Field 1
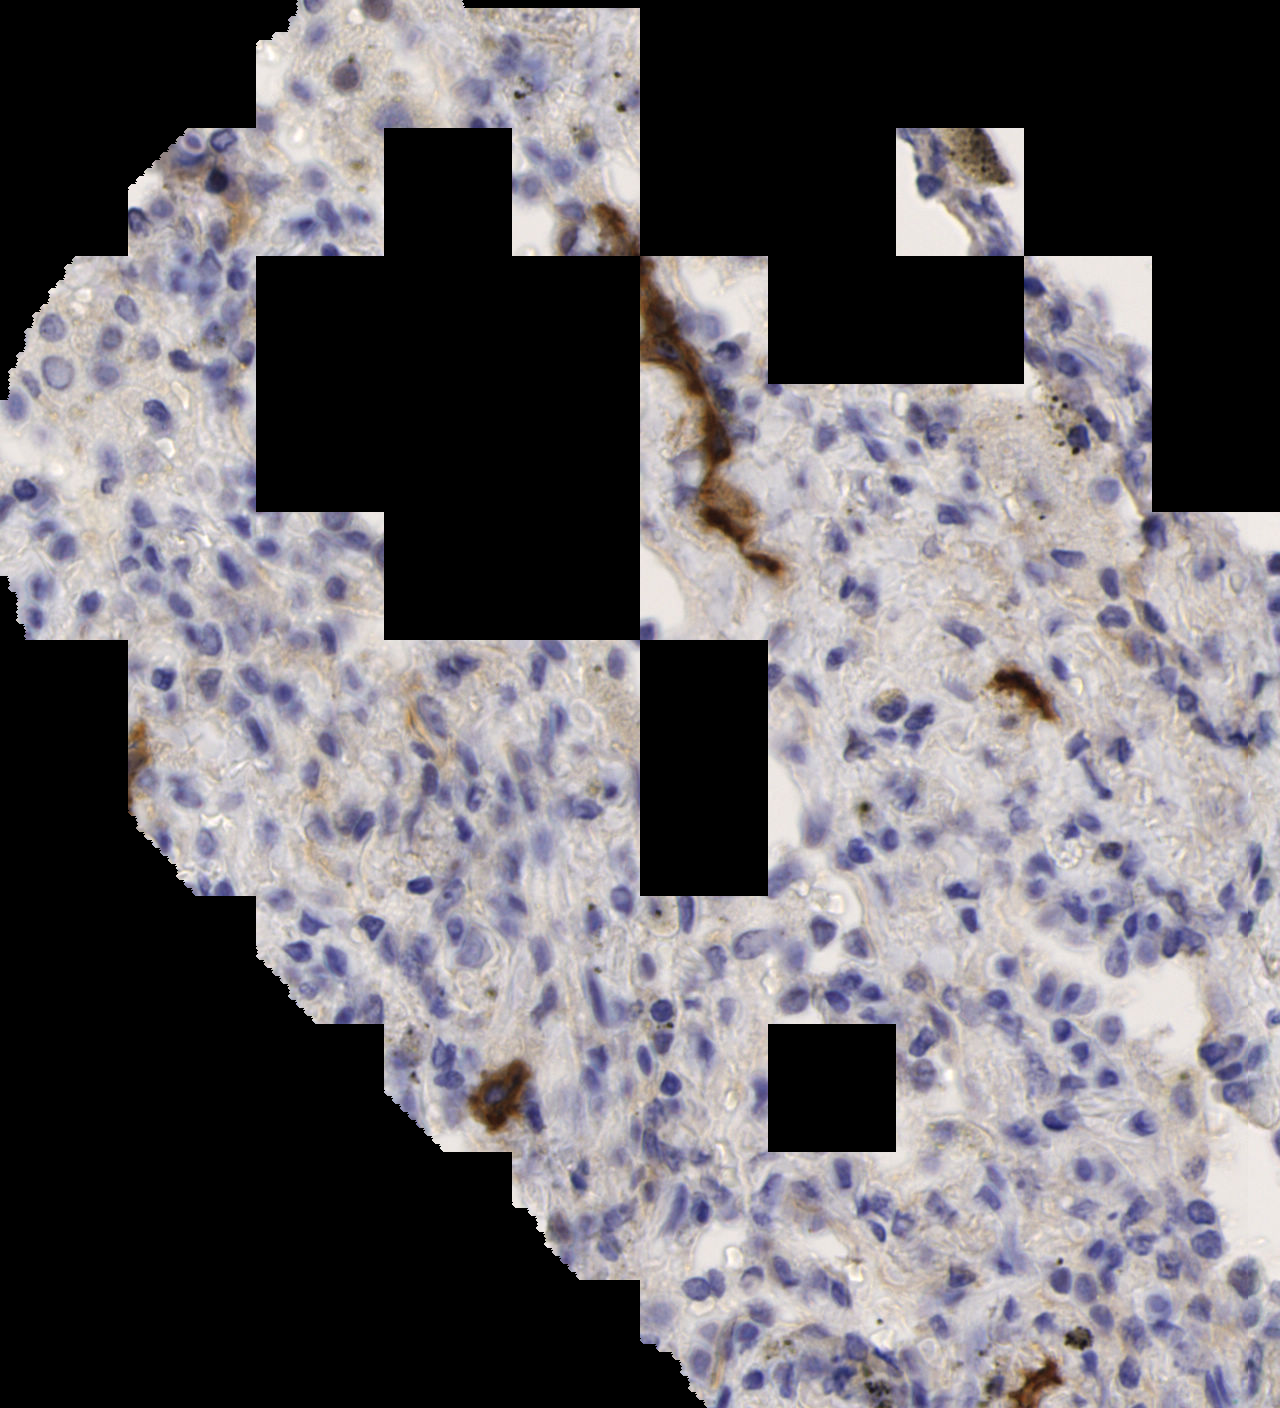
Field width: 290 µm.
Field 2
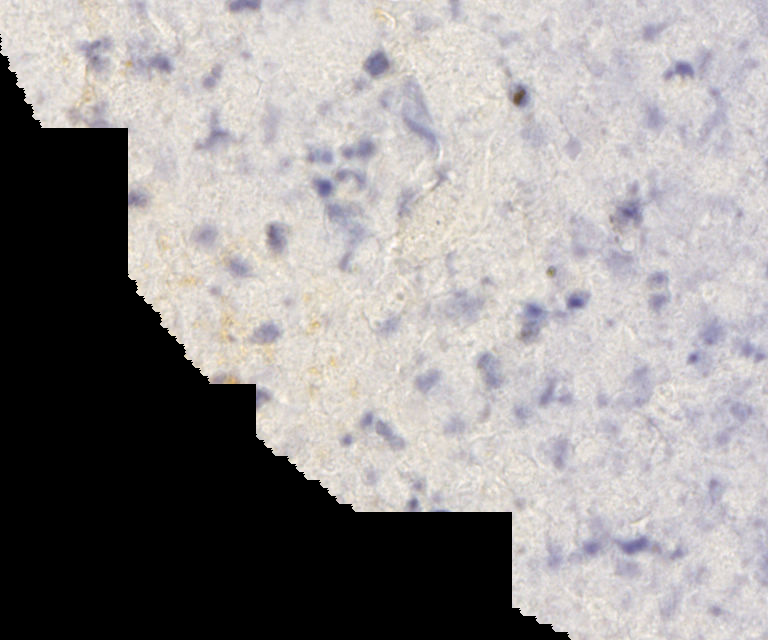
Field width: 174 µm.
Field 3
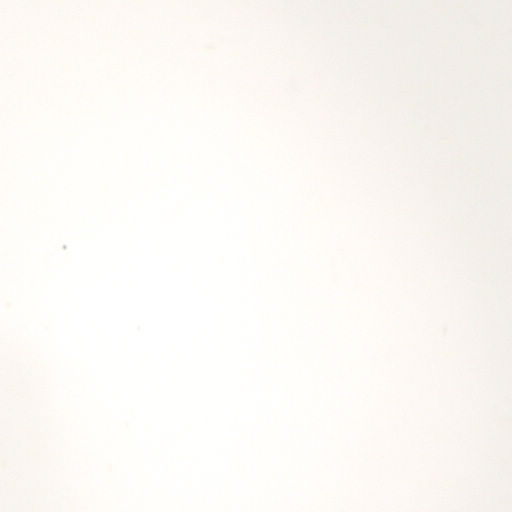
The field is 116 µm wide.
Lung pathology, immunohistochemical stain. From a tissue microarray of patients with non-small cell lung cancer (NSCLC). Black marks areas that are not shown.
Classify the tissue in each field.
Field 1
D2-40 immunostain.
Alveolar tissue.
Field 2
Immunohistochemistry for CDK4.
Necrotic tissue.
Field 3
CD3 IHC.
Background.